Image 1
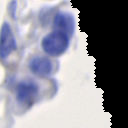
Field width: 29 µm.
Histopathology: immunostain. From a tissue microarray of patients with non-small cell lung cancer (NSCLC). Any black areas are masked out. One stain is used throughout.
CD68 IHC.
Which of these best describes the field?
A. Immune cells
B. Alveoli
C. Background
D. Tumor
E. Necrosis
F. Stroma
B. Alveoli
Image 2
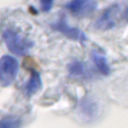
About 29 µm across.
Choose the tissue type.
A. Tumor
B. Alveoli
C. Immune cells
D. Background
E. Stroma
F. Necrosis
B. Alveoli